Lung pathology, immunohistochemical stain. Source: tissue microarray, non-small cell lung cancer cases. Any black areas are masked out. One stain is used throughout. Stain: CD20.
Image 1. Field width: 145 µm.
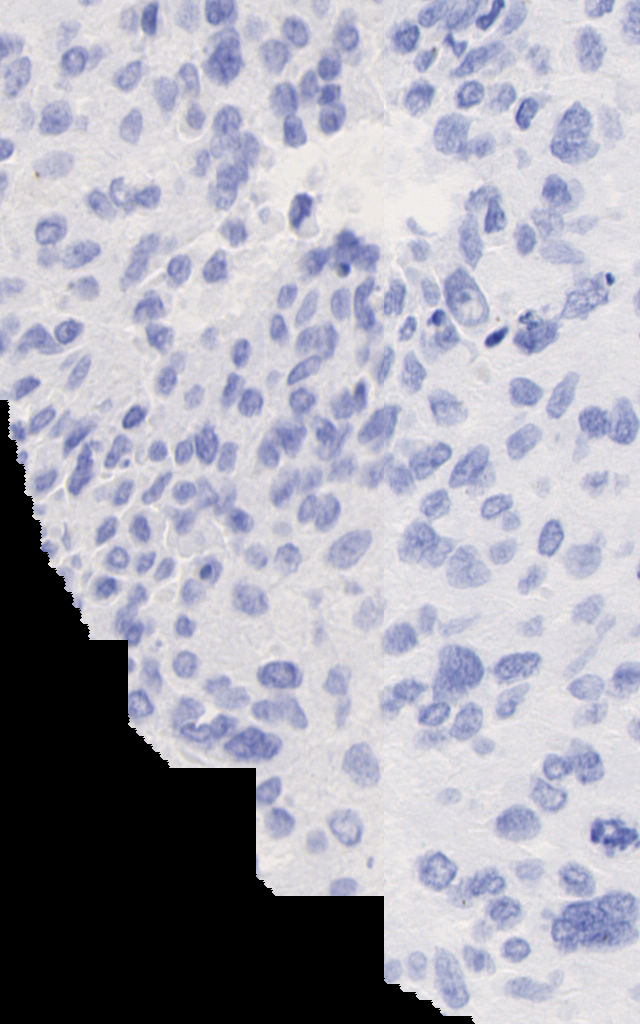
{"tissue": "tumor"}
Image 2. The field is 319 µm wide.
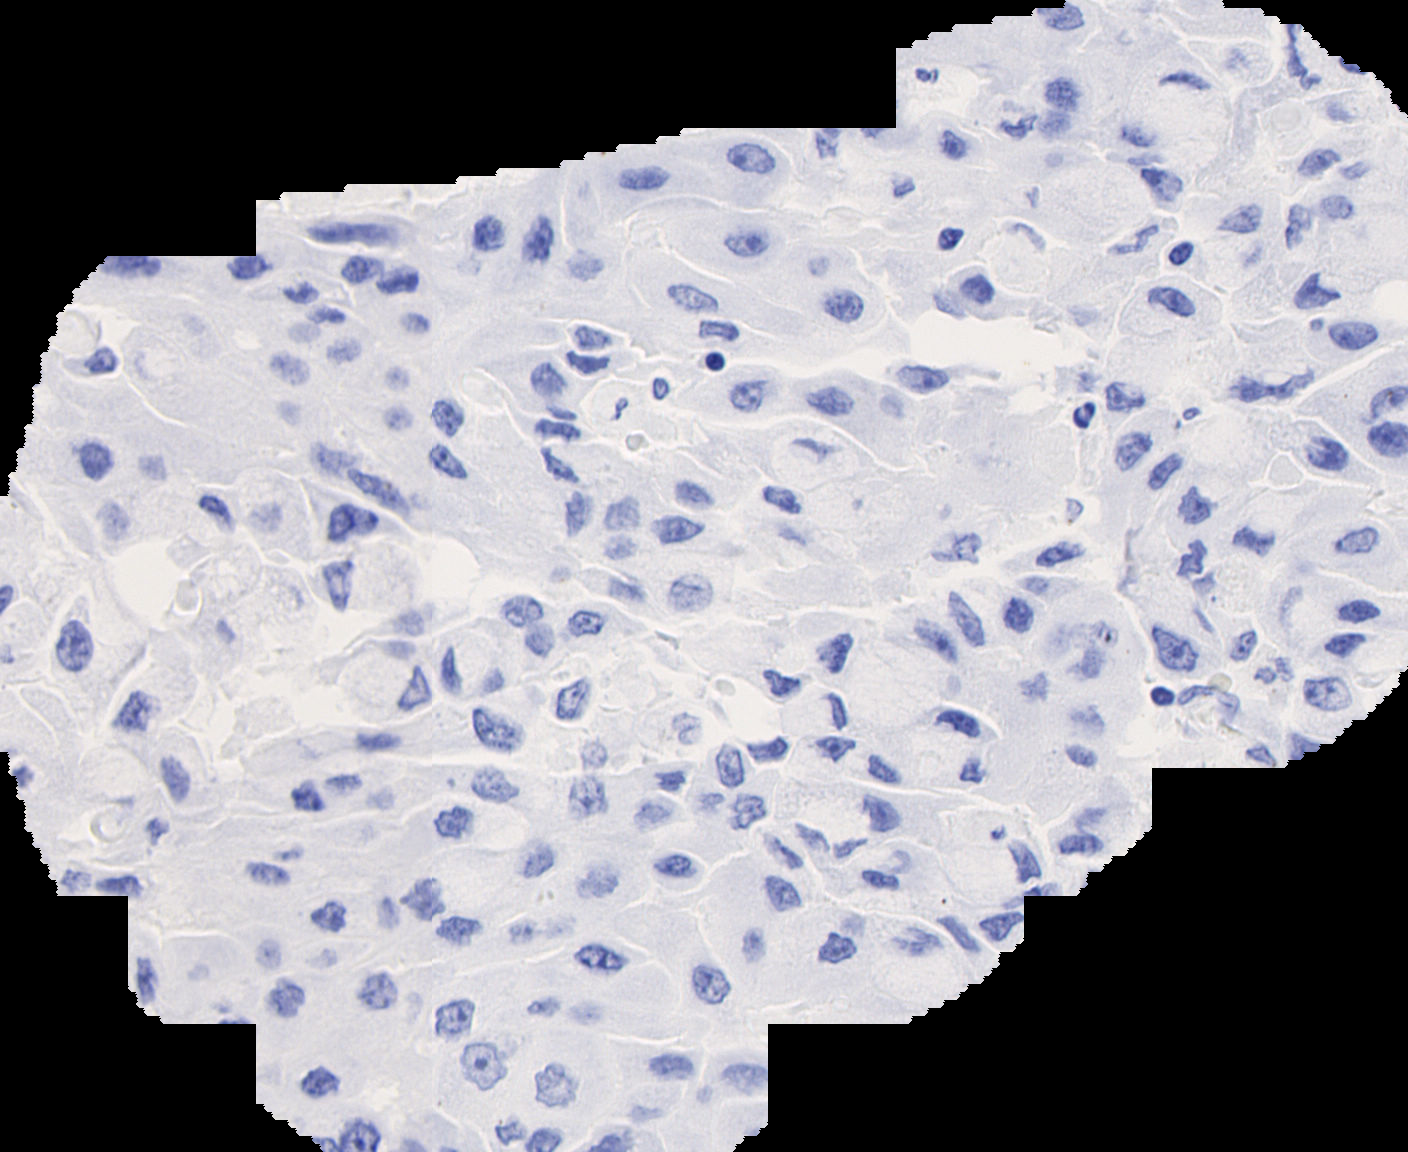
{"tissue": "tumor"}
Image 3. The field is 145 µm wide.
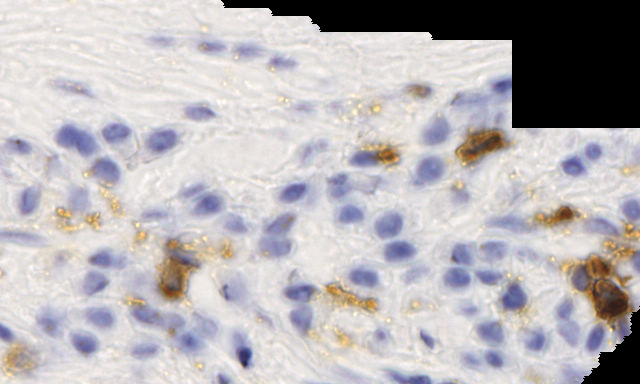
{"tissue": "stroma"}